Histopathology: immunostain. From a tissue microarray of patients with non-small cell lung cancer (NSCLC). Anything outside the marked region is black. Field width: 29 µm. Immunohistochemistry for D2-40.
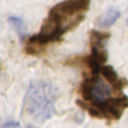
The field consists mainly of alveolar tissue.